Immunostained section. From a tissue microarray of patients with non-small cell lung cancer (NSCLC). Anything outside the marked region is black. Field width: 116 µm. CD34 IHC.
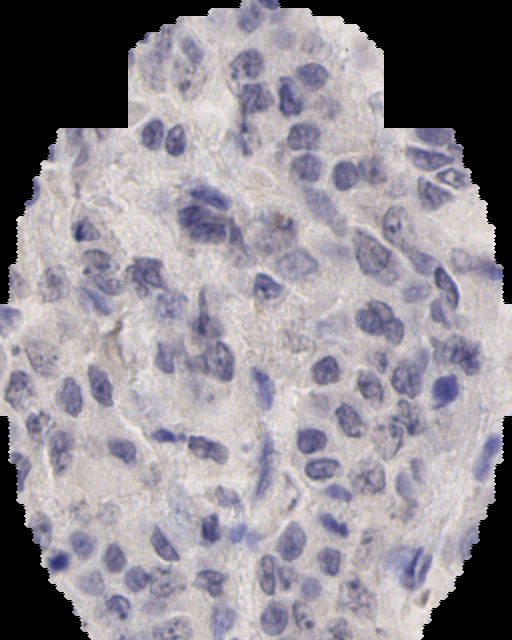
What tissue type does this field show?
Tumor cells.